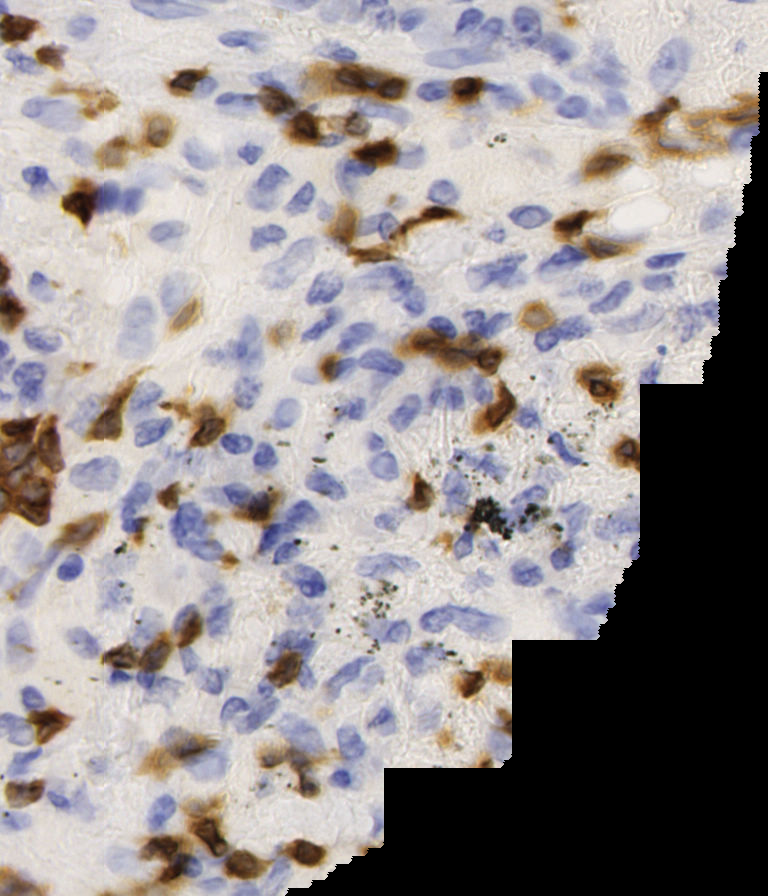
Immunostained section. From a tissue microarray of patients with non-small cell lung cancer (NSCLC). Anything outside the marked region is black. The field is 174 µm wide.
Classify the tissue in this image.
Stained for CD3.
Immune cells.